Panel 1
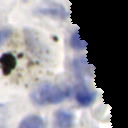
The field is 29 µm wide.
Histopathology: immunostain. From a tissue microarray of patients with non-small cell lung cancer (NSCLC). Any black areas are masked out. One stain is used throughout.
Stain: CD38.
This field shows alveoli.
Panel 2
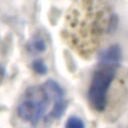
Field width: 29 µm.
Alveoli.